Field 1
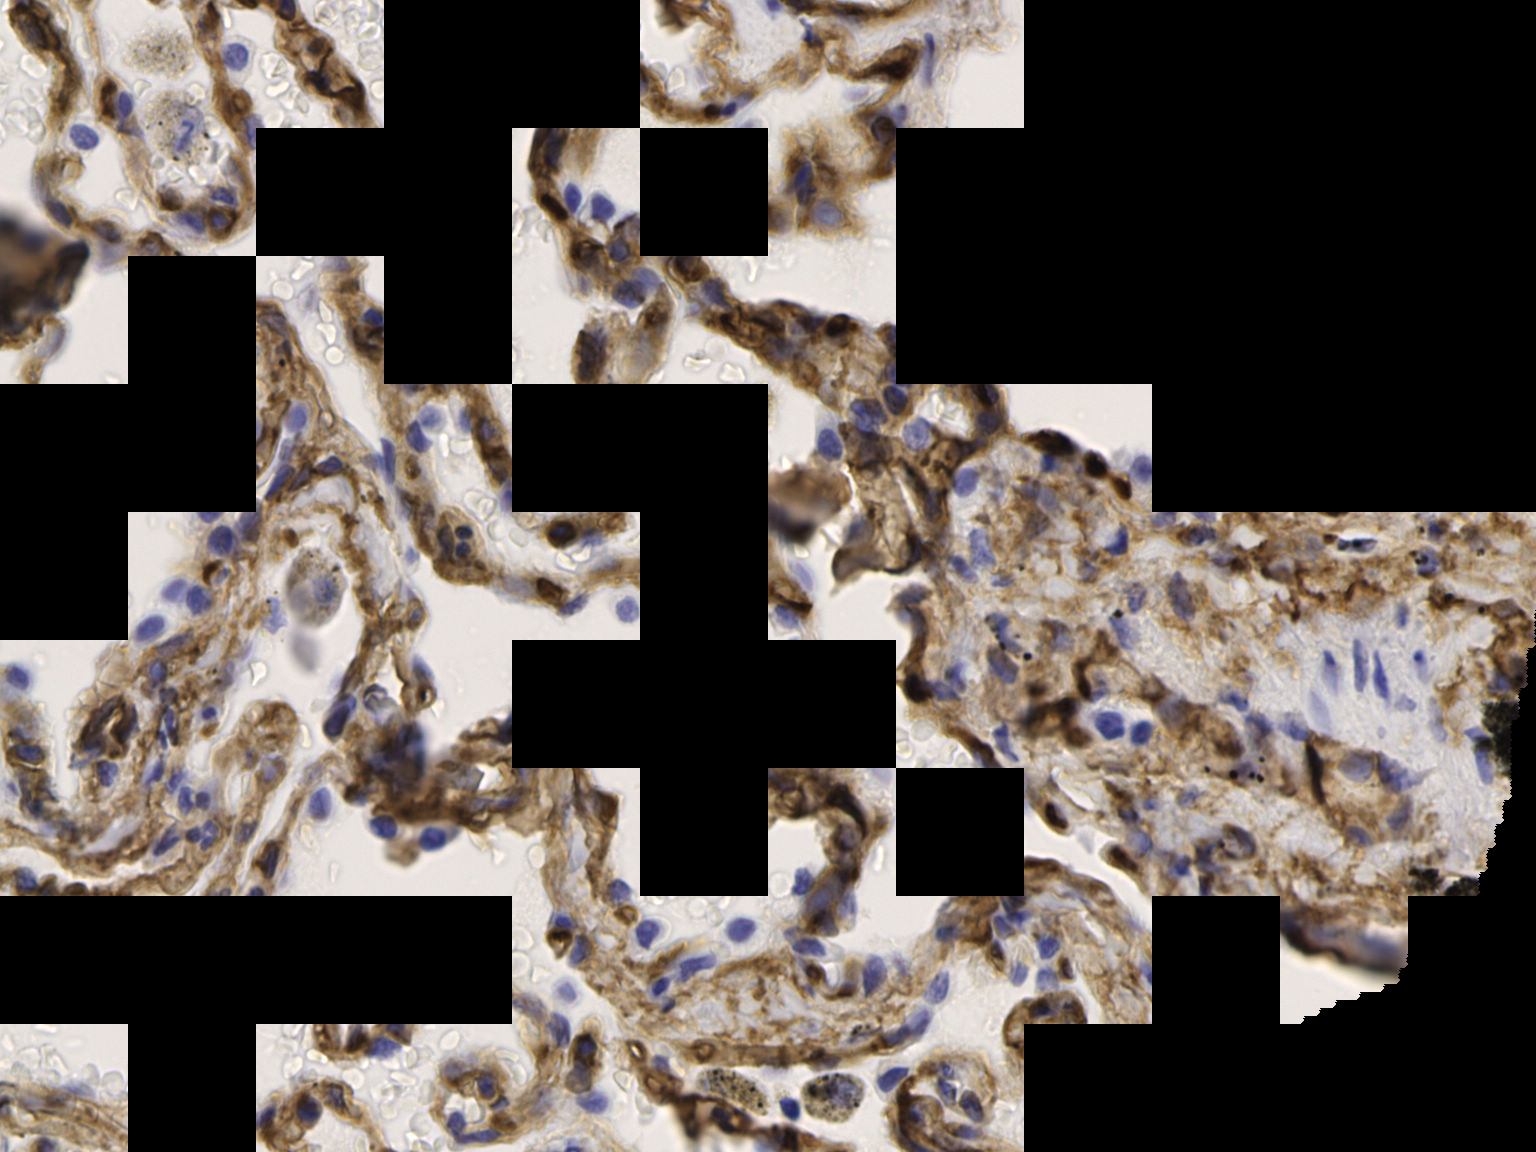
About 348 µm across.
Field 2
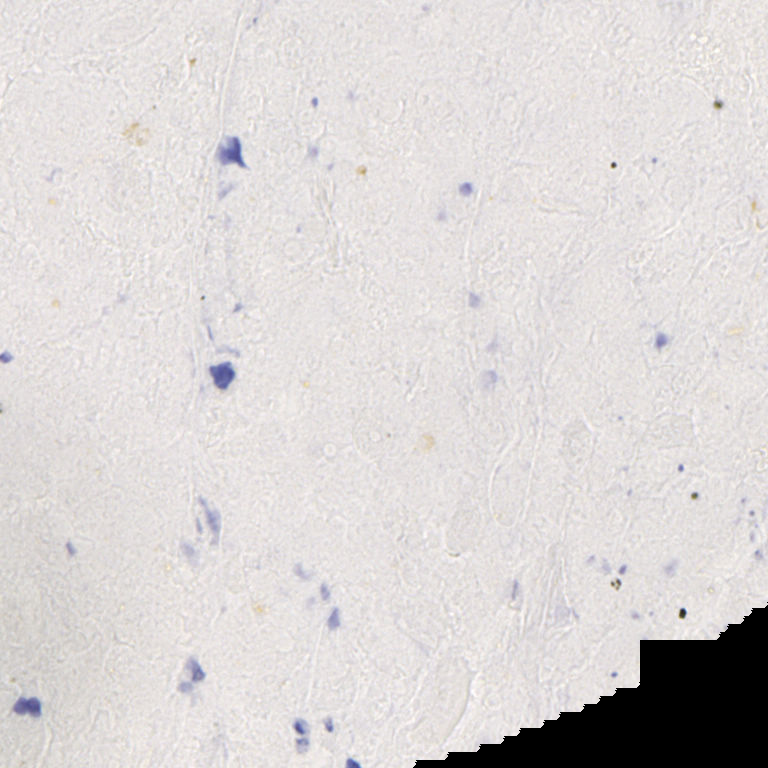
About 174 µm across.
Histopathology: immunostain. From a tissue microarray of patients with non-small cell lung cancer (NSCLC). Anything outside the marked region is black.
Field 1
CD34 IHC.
Predominantly alveolar tissue.
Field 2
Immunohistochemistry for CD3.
Predominantly necrotic tissue.